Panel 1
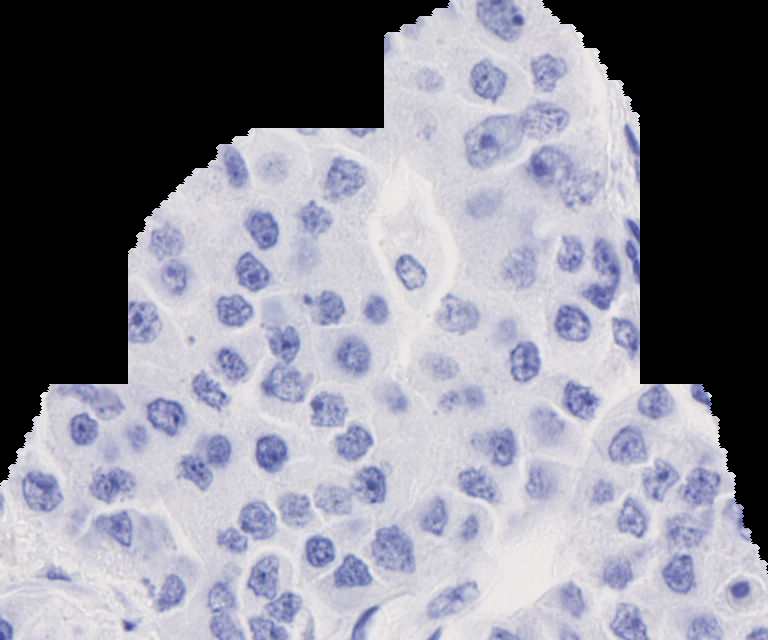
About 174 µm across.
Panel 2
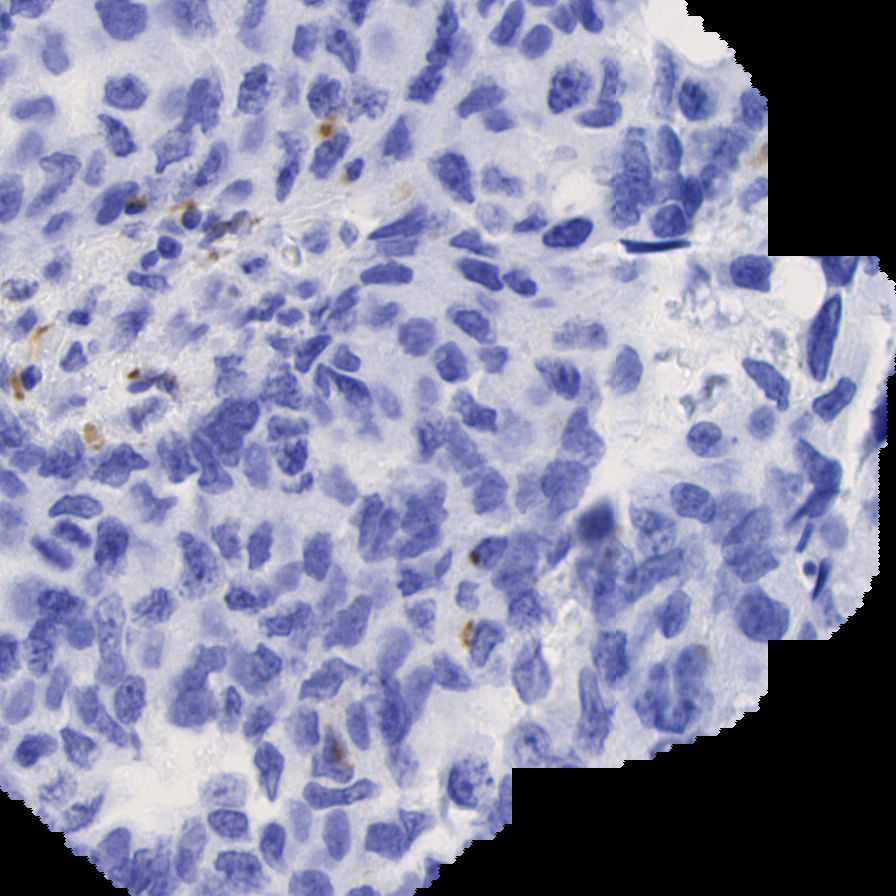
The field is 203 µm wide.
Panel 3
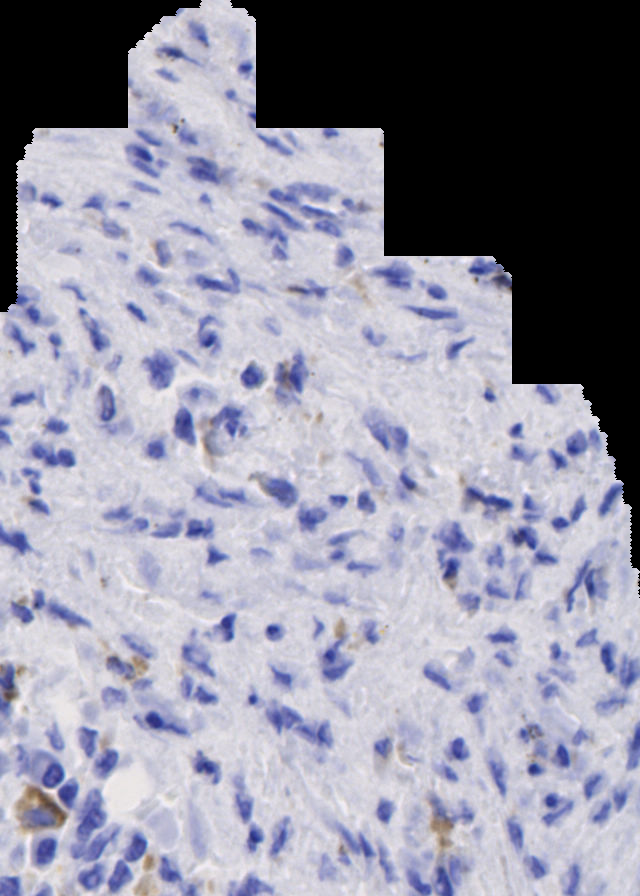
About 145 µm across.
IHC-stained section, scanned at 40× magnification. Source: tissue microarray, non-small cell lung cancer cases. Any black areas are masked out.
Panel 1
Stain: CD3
Tissue: tumor
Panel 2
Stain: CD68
Tissue: tumor
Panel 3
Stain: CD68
Tissue: stroma